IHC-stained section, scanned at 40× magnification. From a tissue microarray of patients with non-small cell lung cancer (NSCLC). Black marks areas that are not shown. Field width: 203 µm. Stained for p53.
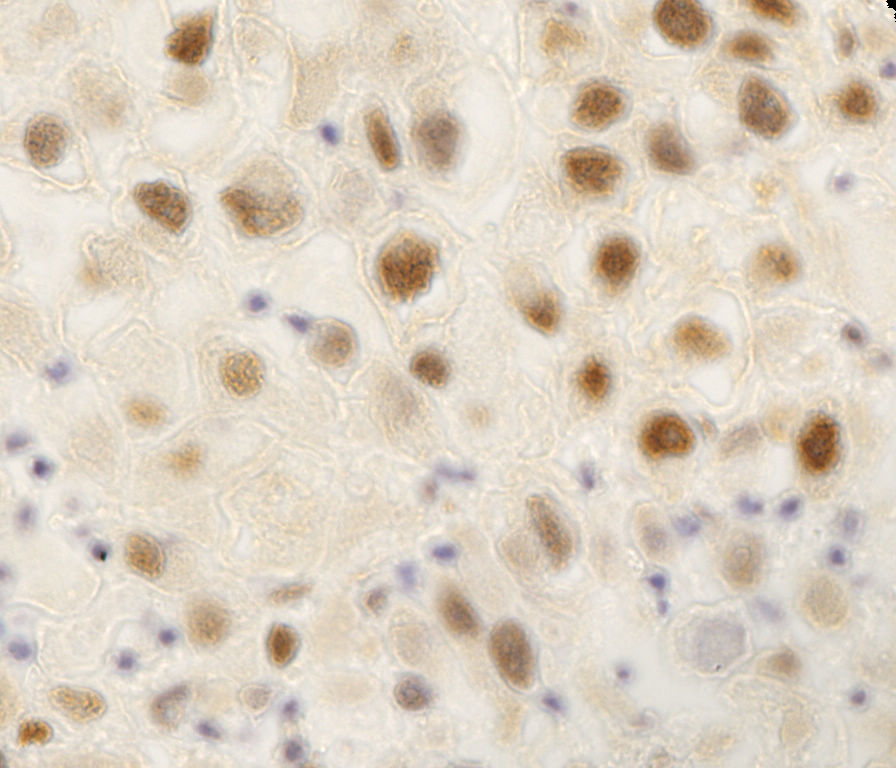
Tumor cells.